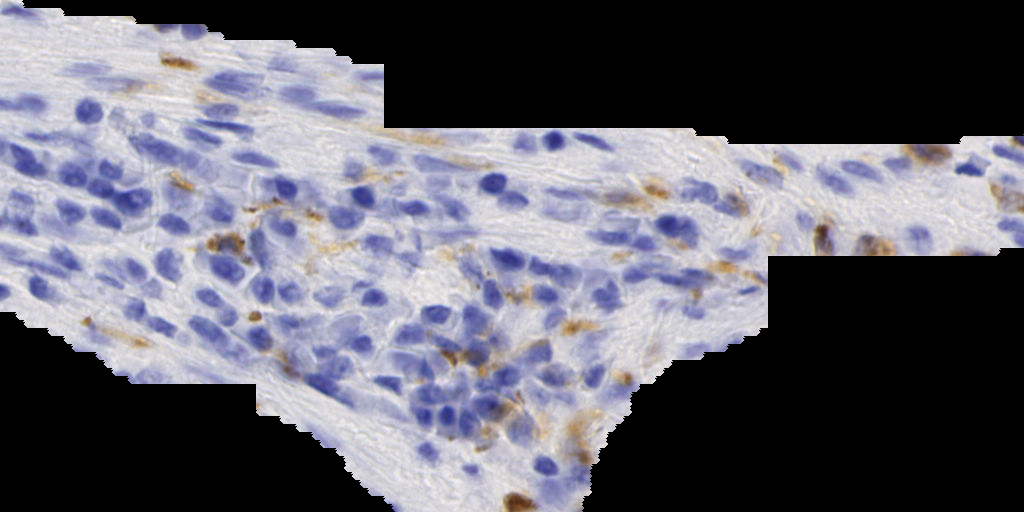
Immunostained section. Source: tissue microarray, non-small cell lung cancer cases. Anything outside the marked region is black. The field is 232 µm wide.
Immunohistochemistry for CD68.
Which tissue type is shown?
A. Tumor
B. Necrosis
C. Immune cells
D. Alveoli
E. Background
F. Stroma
F. Stroma